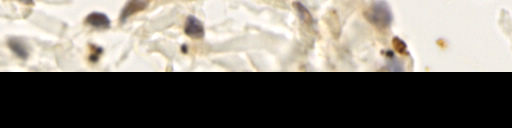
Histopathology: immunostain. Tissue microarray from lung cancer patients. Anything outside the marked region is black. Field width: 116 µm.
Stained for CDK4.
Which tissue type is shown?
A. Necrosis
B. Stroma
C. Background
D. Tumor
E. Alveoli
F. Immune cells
E. Alveoli